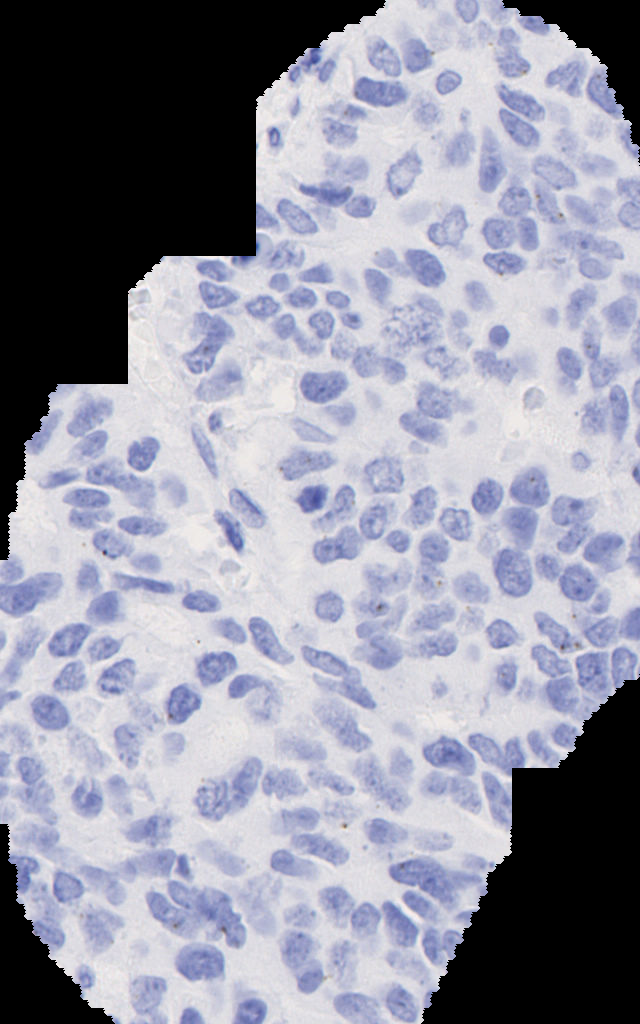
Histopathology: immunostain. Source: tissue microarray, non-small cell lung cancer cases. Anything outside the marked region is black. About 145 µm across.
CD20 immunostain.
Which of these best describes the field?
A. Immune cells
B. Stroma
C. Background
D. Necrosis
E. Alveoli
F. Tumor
F. Tumor